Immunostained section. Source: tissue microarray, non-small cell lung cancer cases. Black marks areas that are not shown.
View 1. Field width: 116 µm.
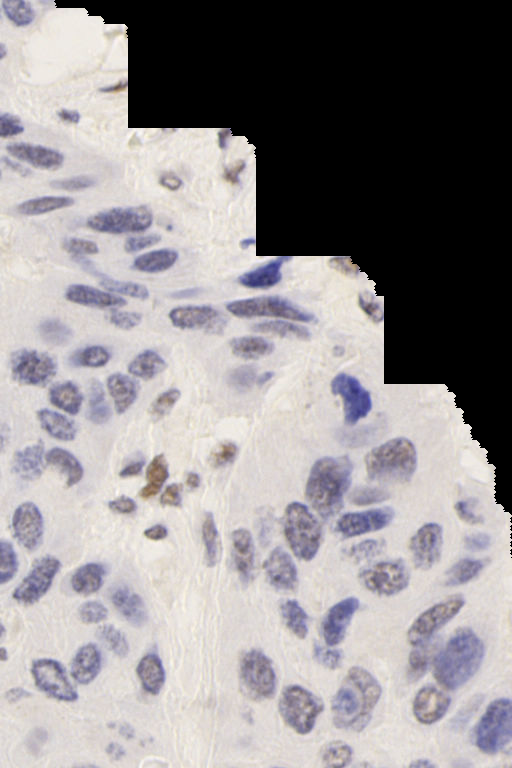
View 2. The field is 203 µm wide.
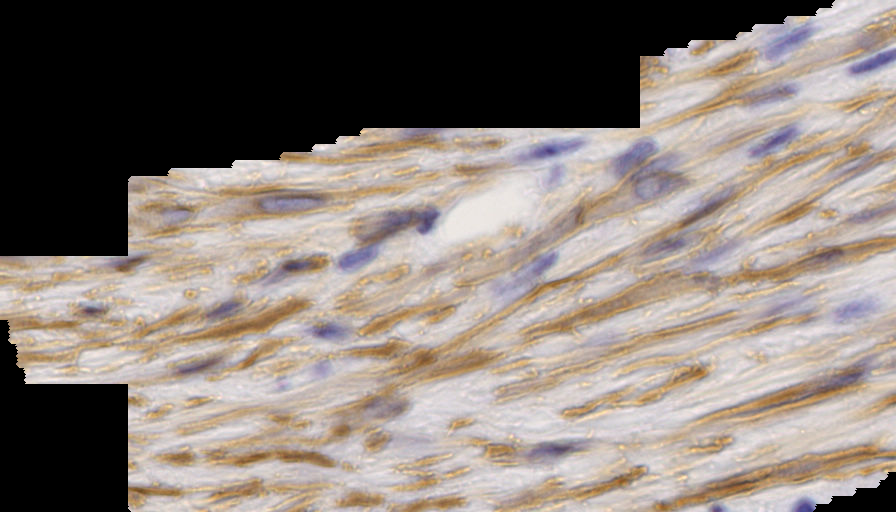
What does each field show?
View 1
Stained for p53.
Tumor.
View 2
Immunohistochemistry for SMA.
Stromal tissue.